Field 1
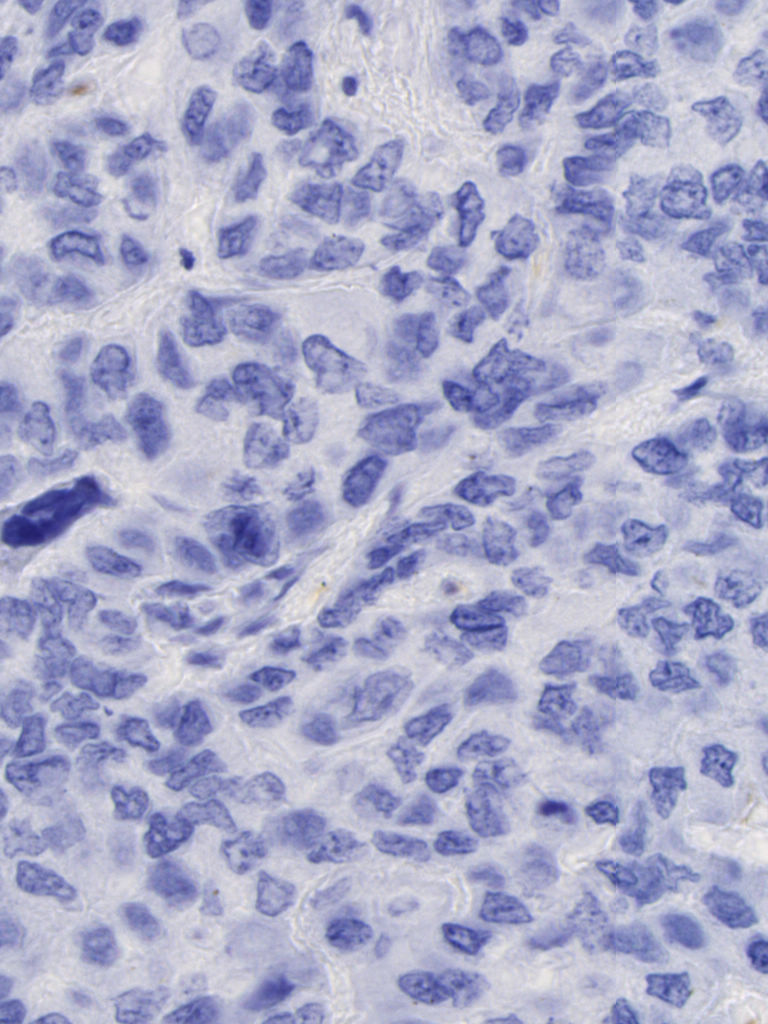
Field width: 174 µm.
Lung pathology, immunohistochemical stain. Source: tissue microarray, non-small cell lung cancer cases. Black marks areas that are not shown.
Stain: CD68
Tissue: tumor
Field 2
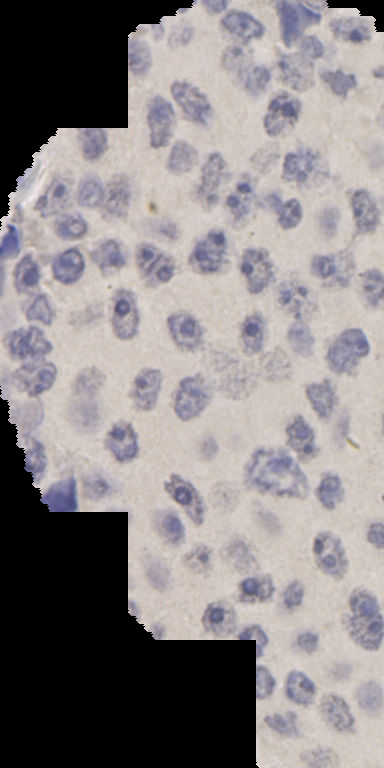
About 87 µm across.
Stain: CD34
Tissue: tumor
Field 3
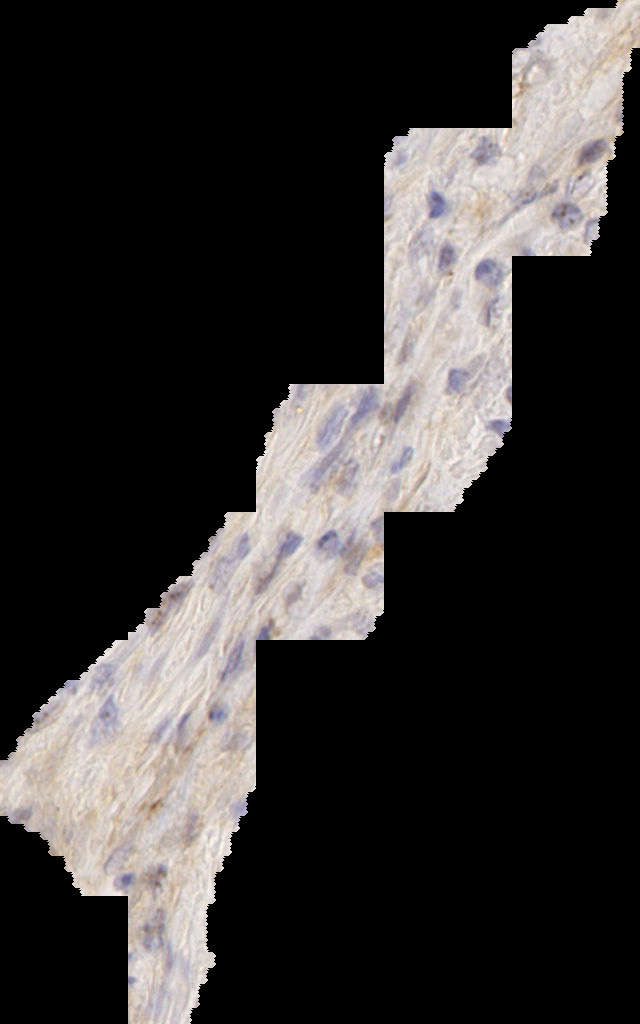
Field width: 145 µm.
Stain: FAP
Tissue: stroma
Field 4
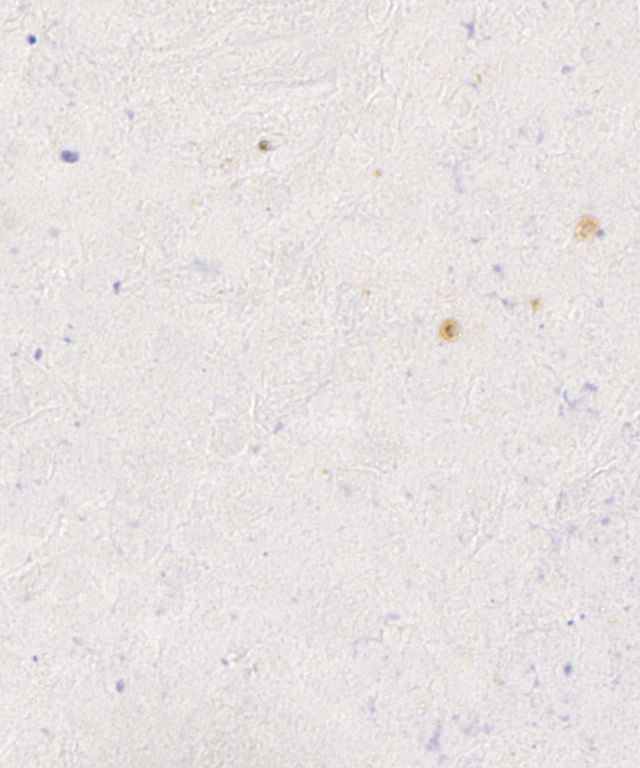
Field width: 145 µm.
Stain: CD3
Tissue: necrosis